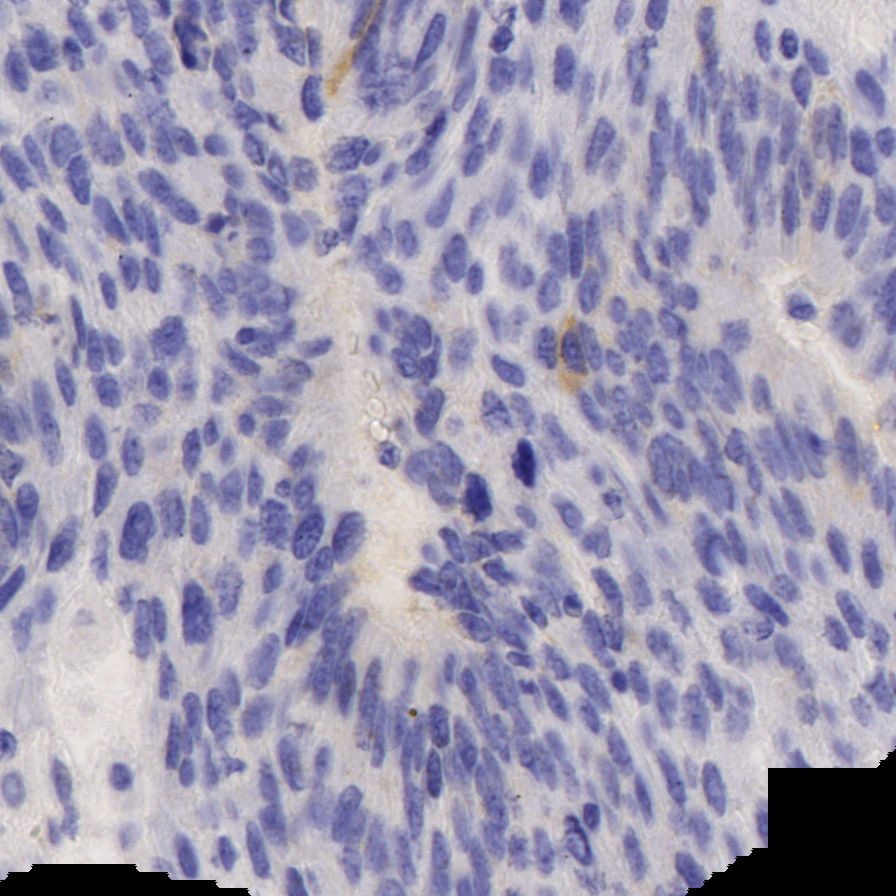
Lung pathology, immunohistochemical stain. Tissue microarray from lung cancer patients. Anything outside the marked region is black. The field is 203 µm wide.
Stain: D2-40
Tissue: tumor